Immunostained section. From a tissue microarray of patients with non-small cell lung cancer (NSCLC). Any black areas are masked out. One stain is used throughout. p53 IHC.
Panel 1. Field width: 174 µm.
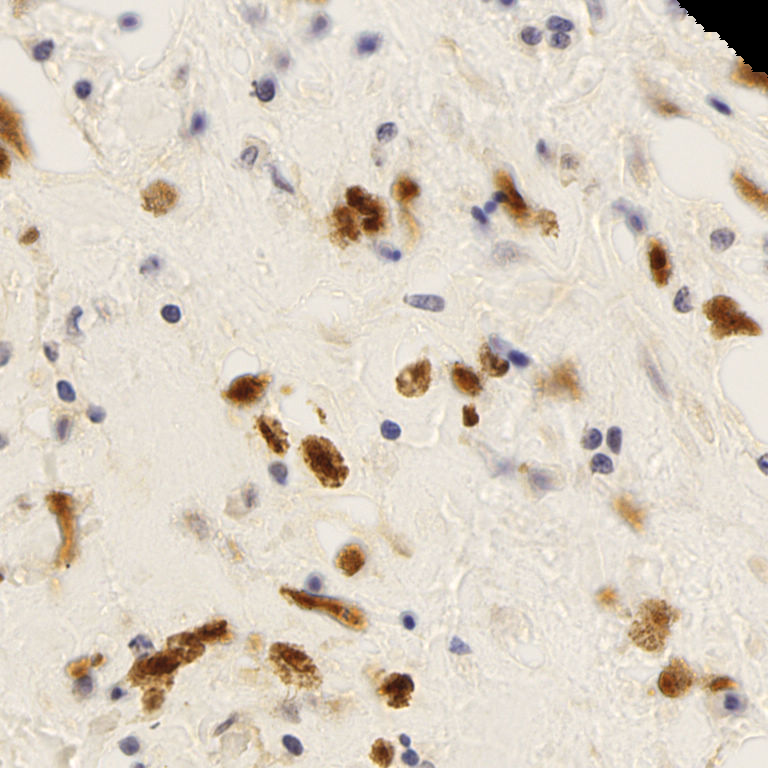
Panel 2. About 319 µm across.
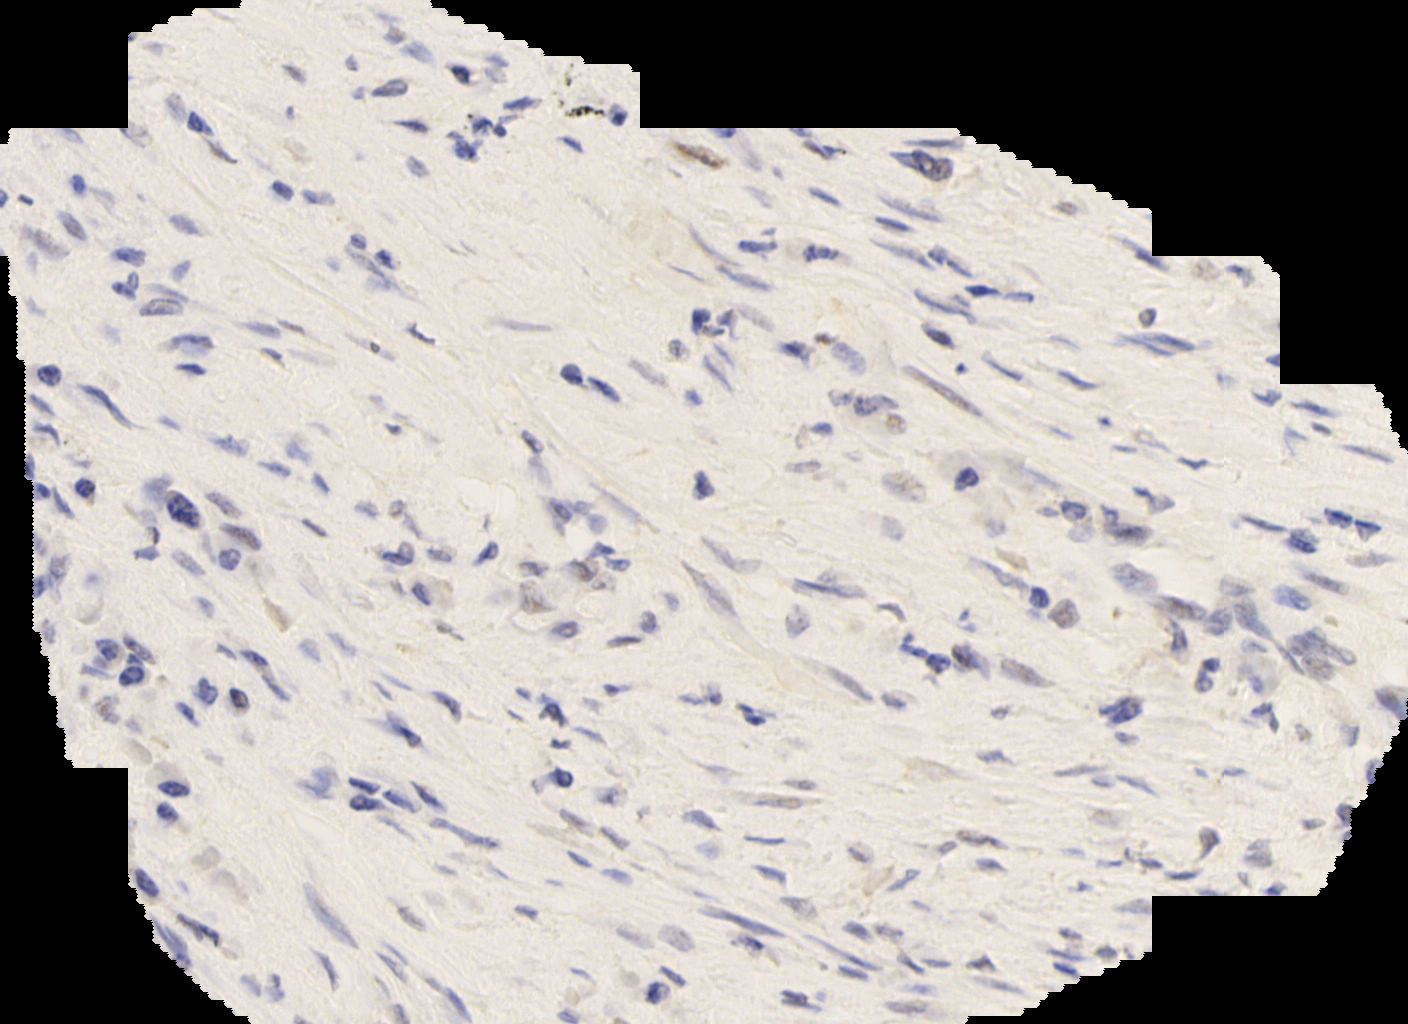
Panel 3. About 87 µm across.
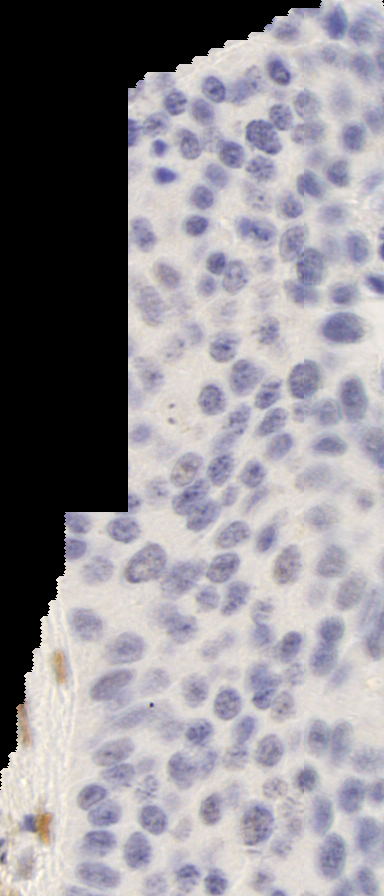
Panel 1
Stromal tissue.
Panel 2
This field shows stromal tissue.
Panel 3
Predominantly tumor cells.